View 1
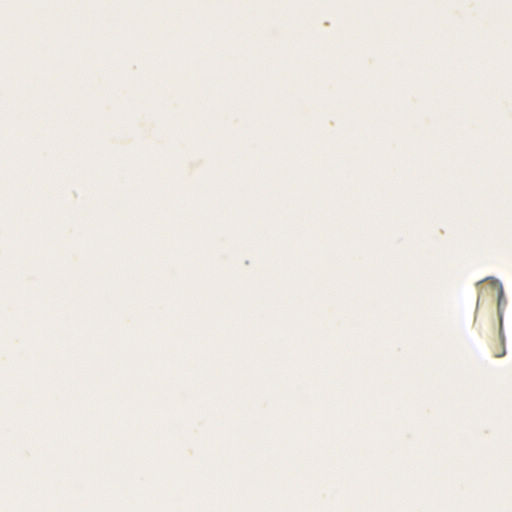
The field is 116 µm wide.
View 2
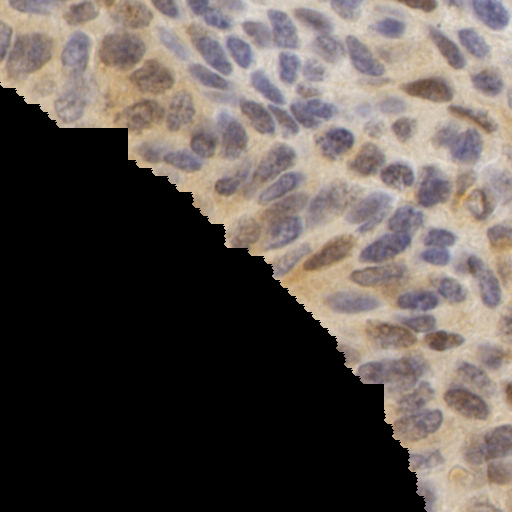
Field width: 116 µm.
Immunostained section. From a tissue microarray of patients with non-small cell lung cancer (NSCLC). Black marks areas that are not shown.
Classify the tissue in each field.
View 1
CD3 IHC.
Background.
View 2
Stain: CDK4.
Tumor tissue.